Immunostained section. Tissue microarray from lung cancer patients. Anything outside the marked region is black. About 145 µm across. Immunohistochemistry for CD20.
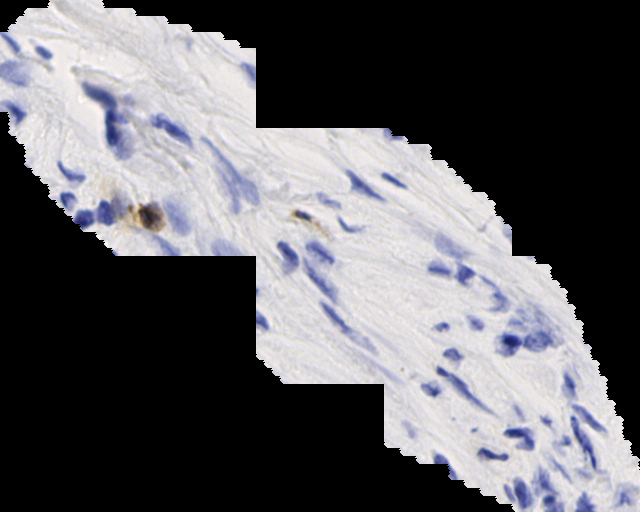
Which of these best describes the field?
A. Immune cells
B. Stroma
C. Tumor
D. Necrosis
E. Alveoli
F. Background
B. Stroma